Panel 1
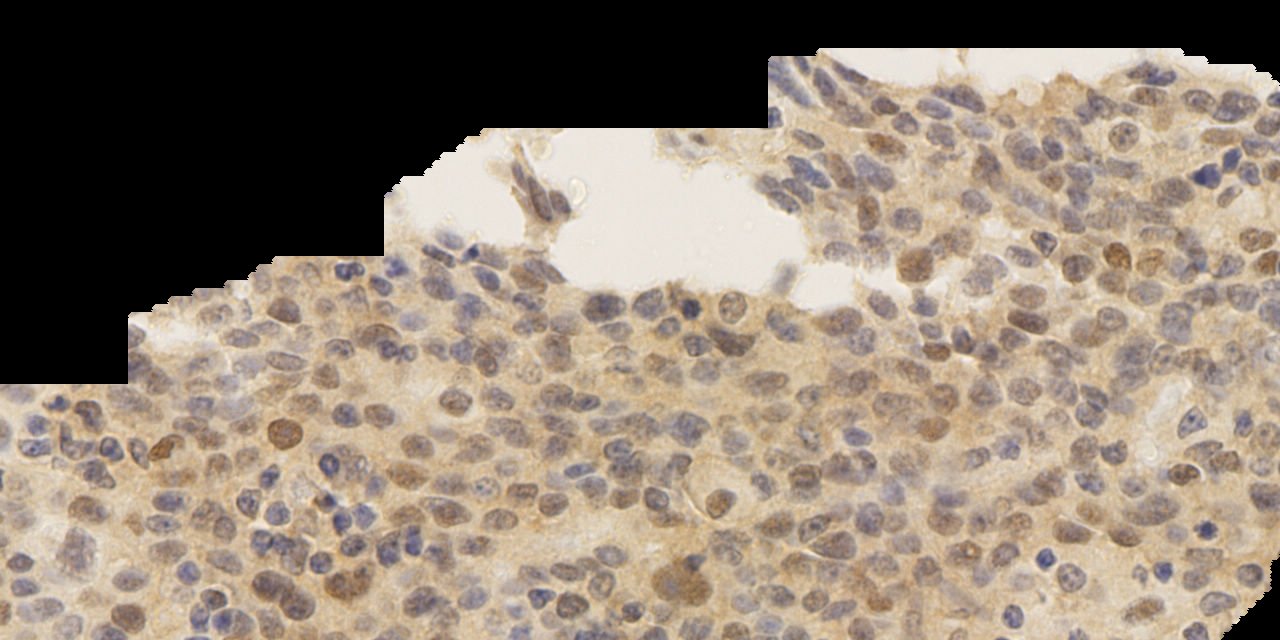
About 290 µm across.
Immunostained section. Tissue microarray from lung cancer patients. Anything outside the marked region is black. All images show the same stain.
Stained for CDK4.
{"tissue": "tumor"}
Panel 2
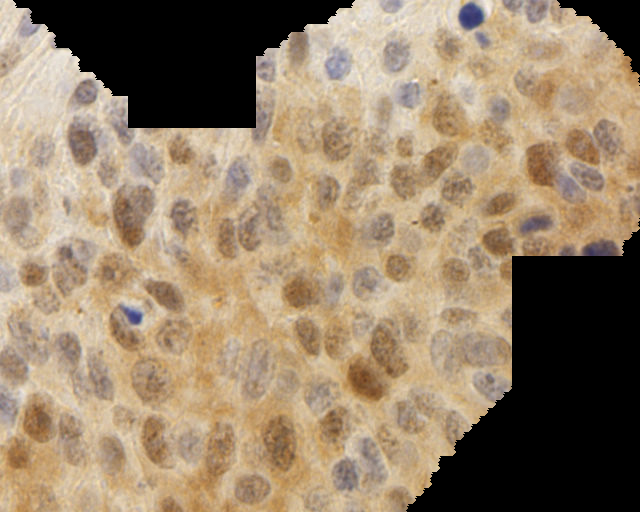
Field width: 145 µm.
{"tissue": "tumor"}